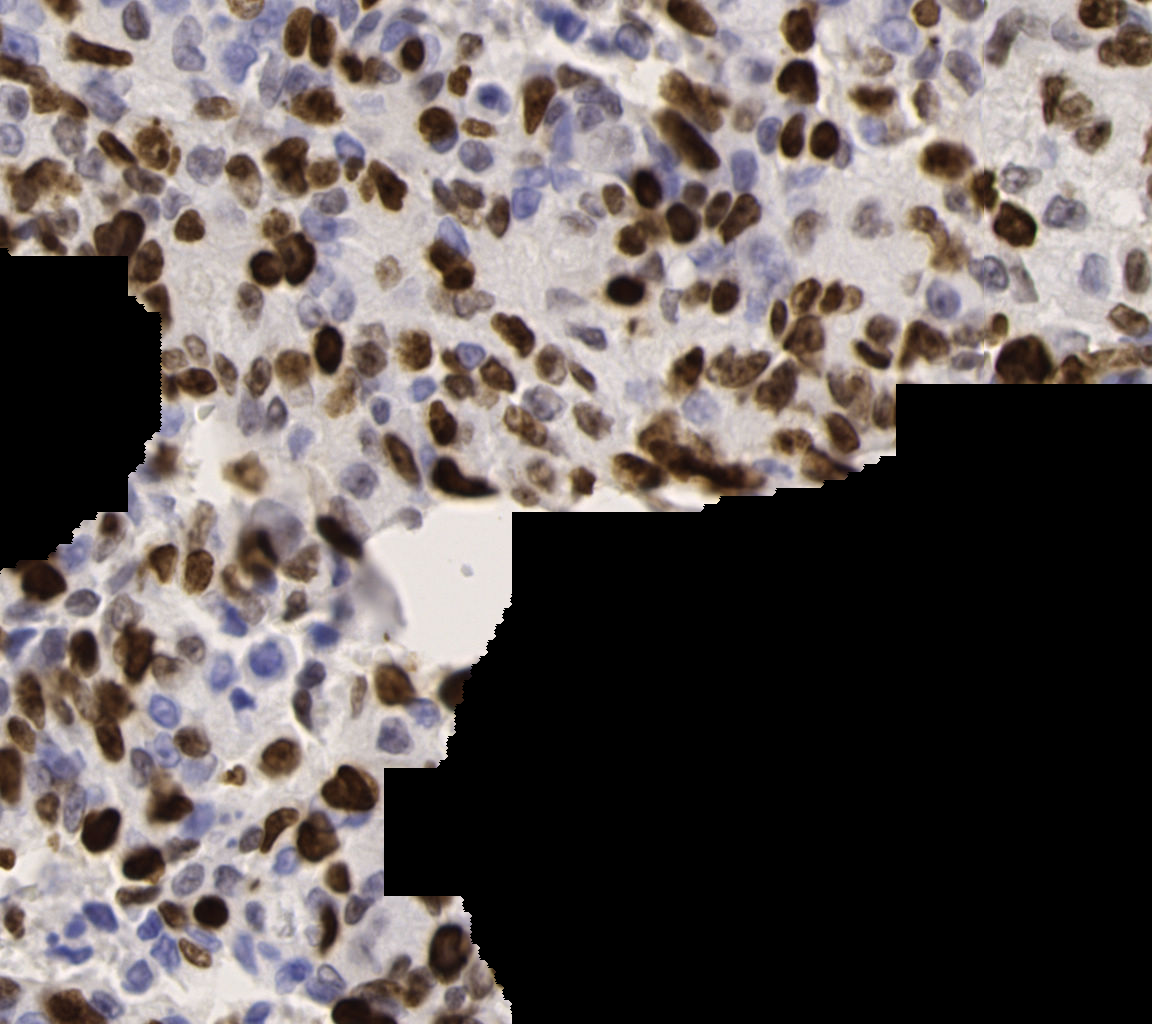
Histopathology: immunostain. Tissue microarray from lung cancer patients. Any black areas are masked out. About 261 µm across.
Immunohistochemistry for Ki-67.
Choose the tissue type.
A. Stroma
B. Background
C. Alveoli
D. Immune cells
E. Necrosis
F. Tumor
F. Tumor